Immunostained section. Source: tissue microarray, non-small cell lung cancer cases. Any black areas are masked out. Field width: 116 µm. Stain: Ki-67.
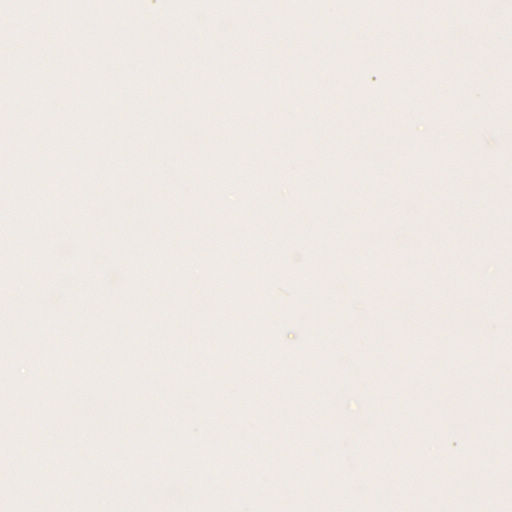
Background.